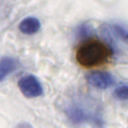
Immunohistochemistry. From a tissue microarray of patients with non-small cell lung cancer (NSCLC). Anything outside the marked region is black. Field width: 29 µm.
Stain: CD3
Tissue: alveoli